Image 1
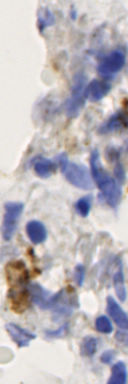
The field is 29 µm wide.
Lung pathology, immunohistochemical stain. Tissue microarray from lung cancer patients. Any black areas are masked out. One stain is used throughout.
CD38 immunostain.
Alveolar tissue.
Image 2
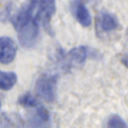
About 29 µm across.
Tissue type: alveolar tissue.
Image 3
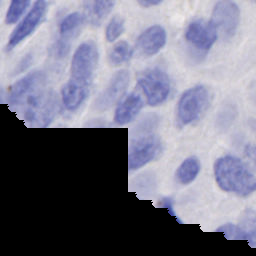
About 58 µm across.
The field consists mainly of tumor.
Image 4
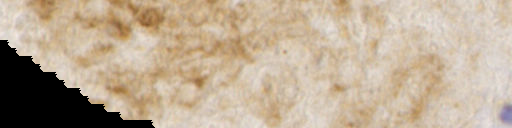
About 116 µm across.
Tissue type: necrotic tissue.